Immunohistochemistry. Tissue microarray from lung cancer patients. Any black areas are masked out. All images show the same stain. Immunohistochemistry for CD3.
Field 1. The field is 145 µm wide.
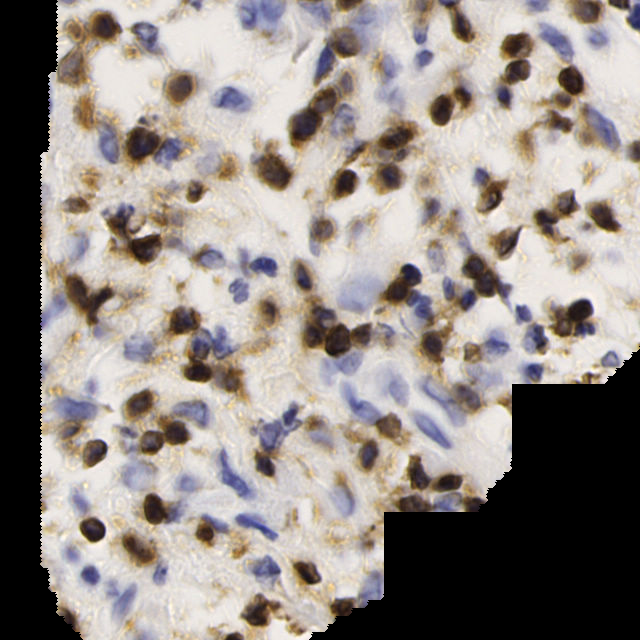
Predominantly immune cells.
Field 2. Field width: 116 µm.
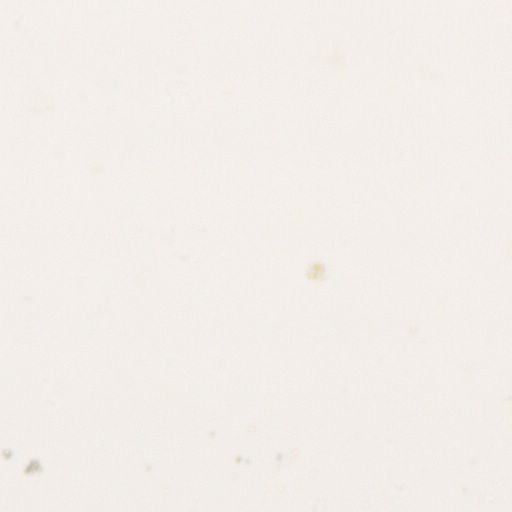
Background.